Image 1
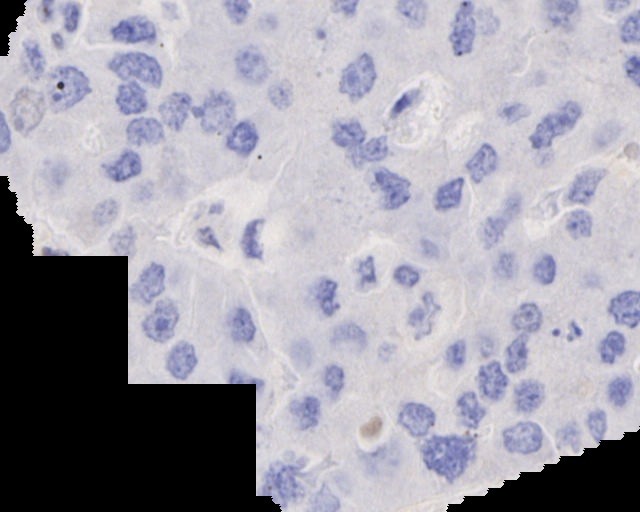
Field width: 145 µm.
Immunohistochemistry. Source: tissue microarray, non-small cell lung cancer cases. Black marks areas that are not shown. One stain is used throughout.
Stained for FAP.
This field shows tumor.
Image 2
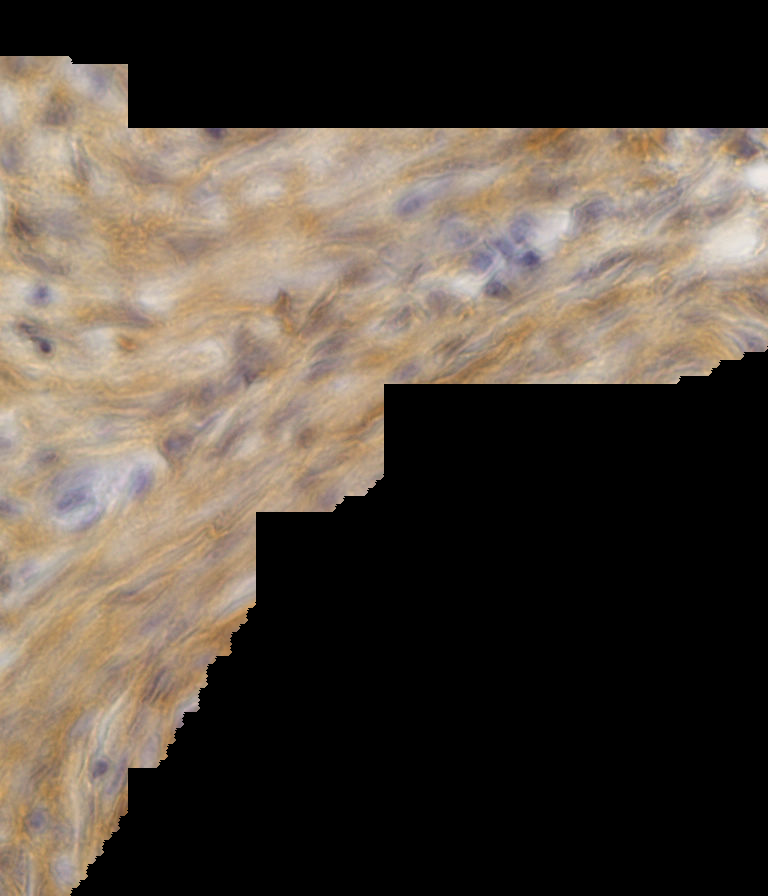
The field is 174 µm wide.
Stromal tissue.